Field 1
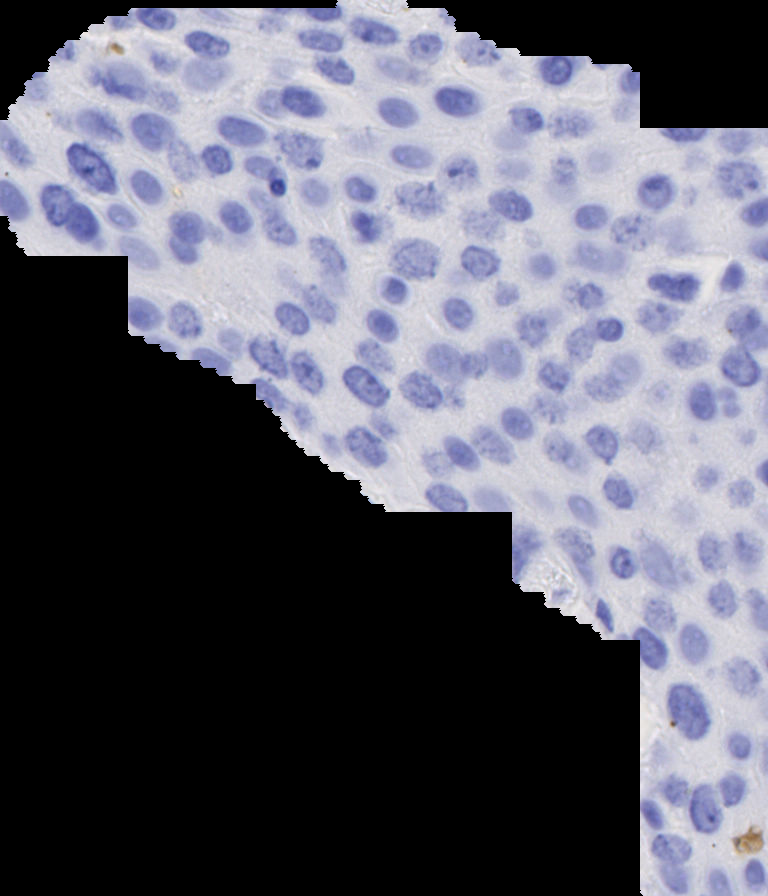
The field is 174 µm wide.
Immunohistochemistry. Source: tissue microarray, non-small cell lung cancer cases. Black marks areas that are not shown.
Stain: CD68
Tissue: tumor
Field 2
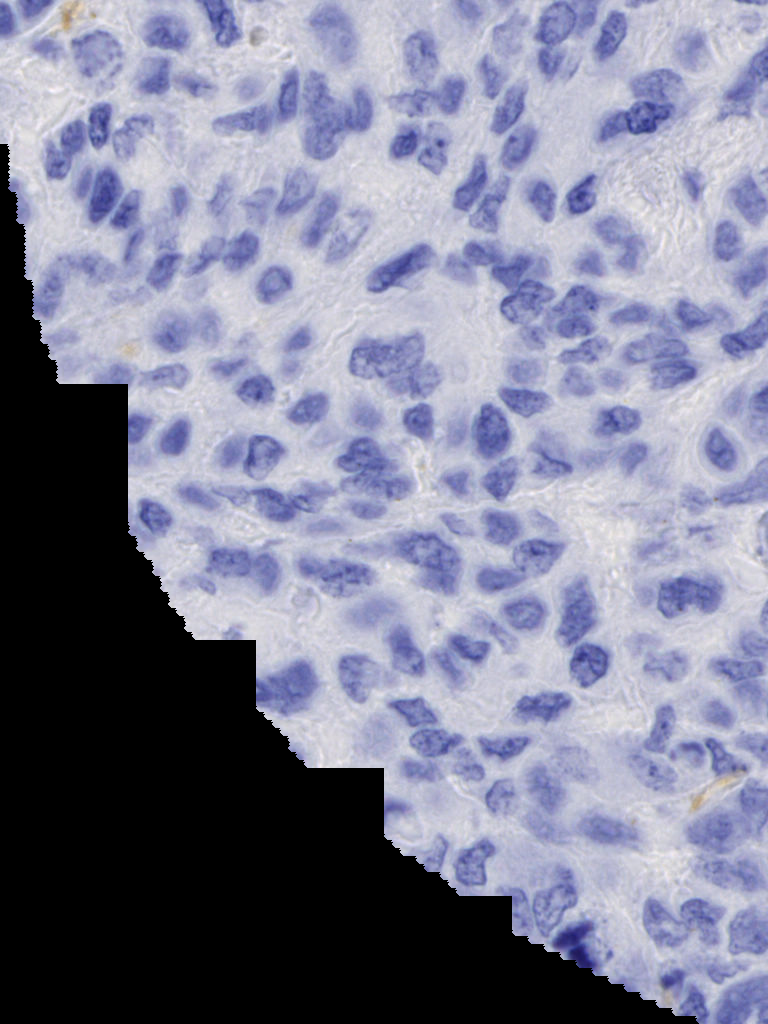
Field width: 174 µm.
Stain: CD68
Tissue: tumor